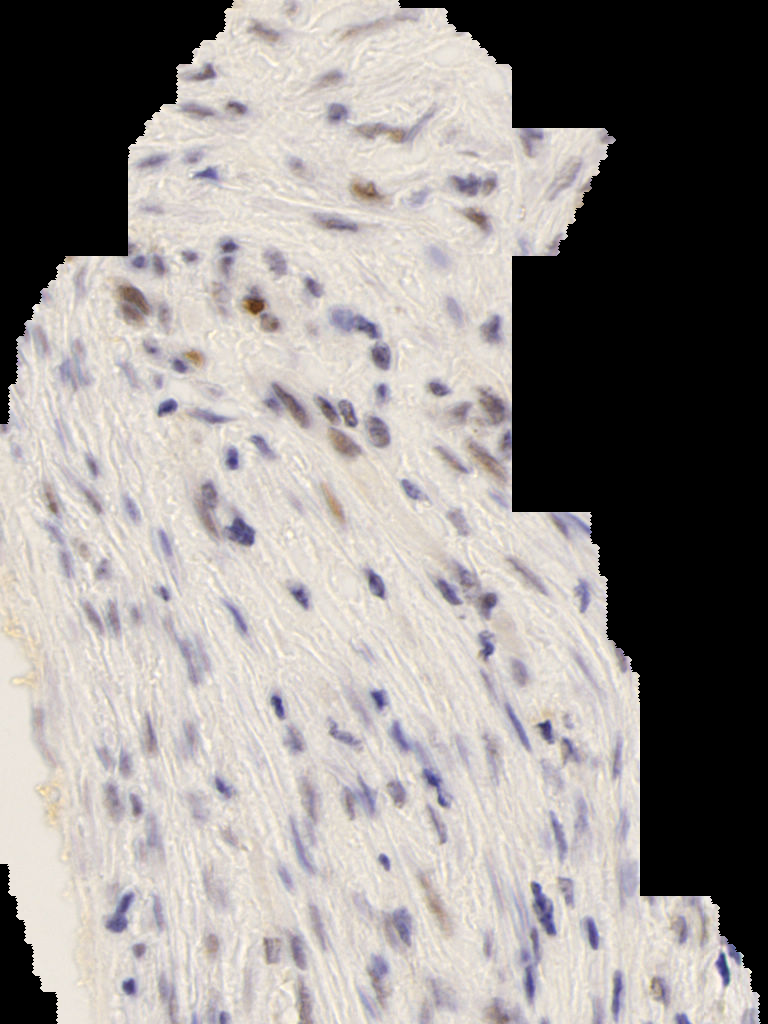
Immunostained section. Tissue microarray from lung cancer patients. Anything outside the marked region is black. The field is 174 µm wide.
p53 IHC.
Predominantly stroma.